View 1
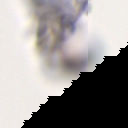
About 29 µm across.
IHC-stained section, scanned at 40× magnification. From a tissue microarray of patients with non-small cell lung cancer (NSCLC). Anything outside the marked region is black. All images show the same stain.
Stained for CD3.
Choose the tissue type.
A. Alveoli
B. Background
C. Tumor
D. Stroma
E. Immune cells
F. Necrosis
A. Alveoli
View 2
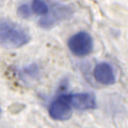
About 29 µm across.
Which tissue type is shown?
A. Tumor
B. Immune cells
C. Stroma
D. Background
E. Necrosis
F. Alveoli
F. Alveoli